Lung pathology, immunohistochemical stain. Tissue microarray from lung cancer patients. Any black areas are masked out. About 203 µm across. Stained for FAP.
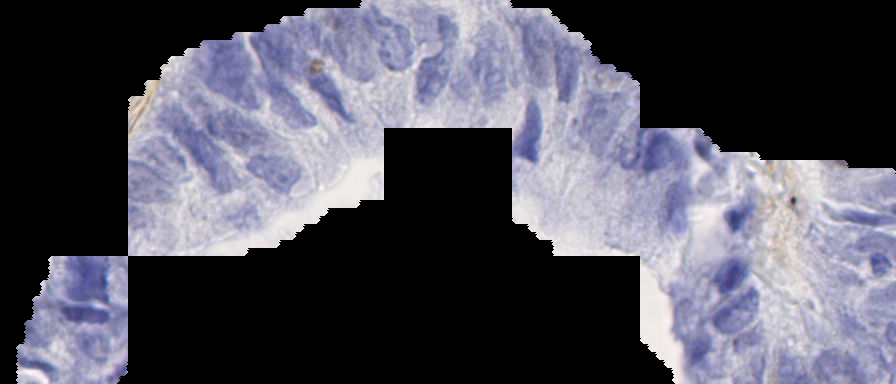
Tissue: tumor